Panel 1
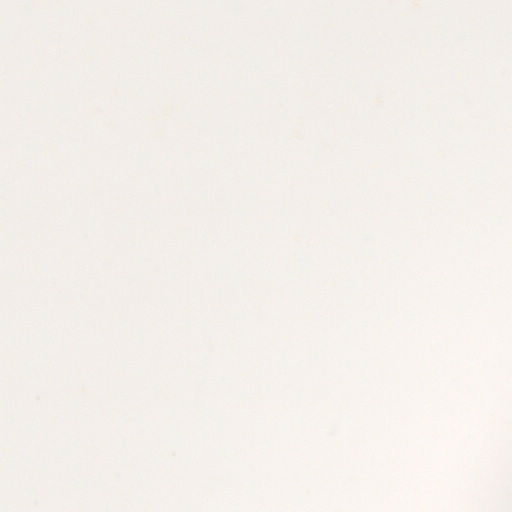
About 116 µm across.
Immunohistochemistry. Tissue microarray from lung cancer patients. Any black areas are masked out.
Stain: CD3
Tissue: background
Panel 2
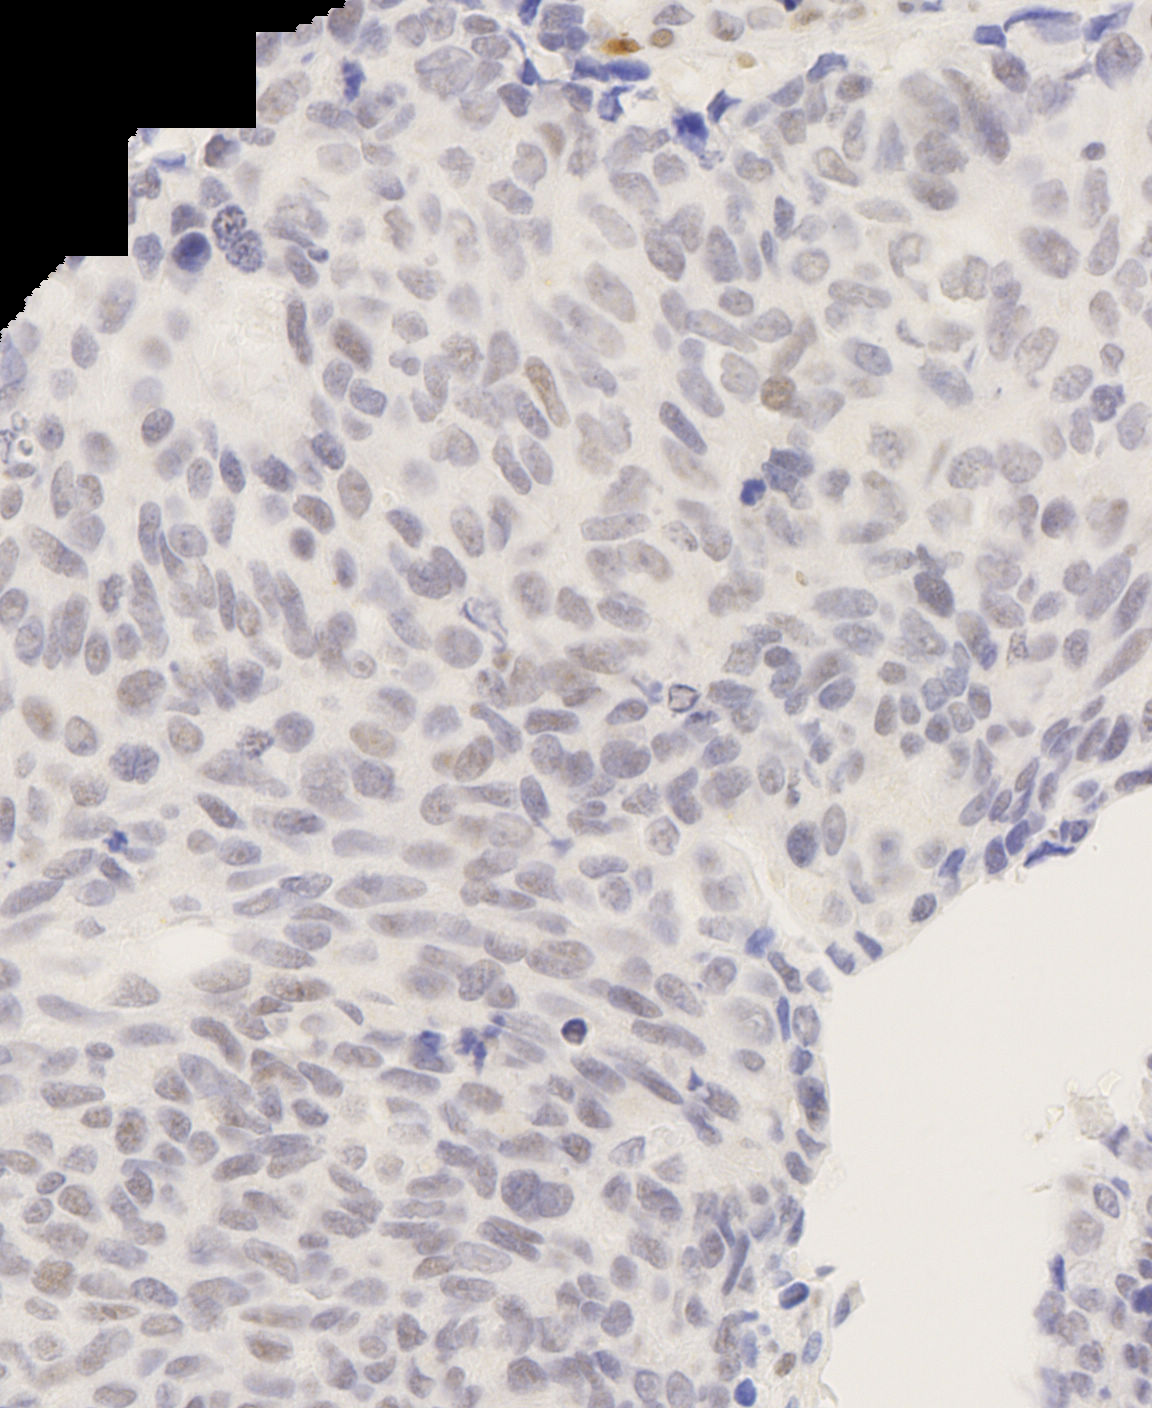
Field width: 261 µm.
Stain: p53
Tissue: tumor
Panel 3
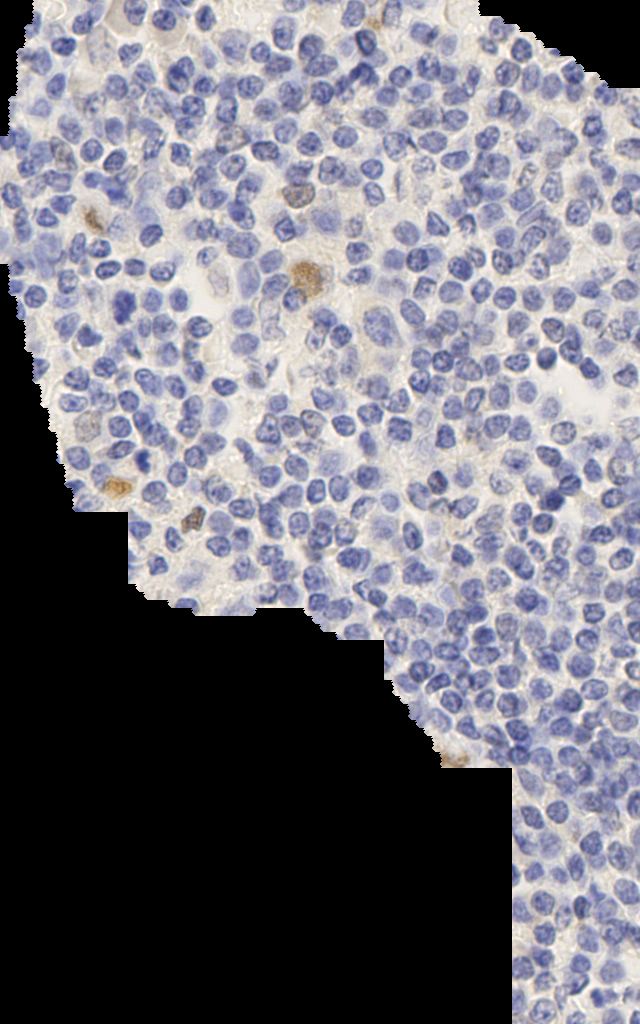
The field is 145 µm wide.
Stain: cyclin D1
Tissue: immune cells